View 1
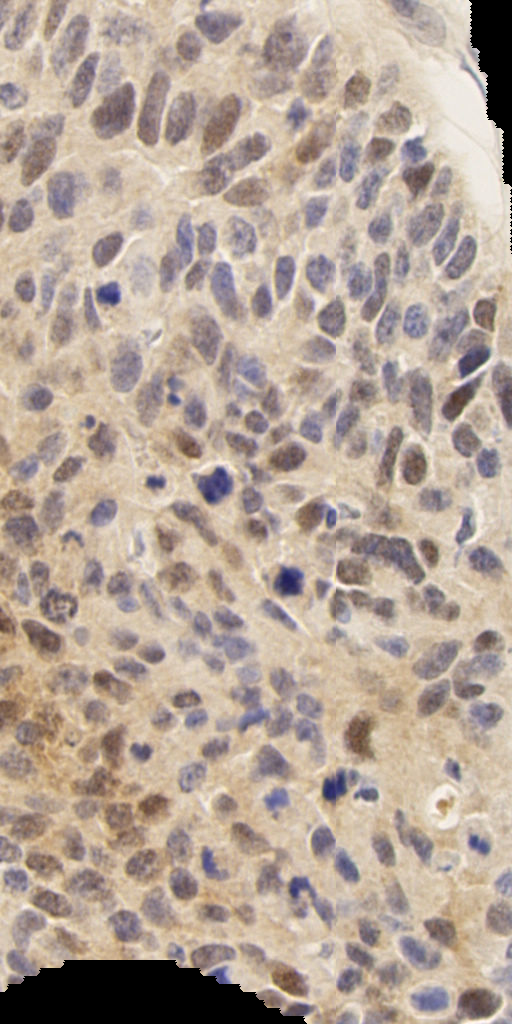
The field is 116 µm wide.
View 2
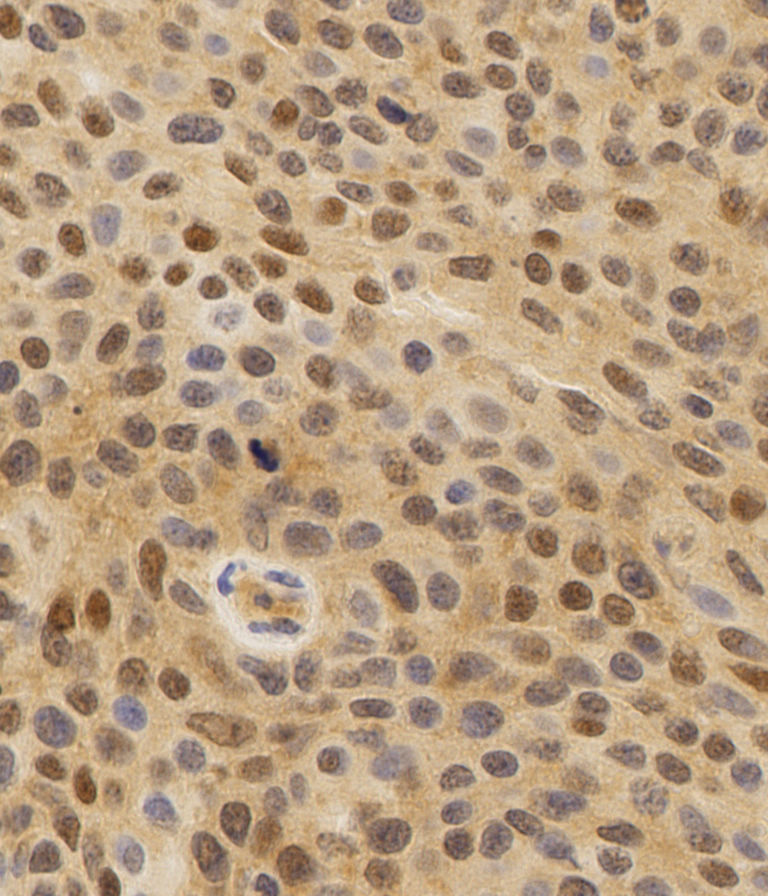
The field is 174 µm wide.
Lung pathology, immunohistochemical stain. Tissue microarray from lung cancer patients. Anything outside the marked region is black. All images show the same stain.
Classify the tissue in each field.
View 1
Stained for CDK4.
Tumor.
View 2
Tumor.